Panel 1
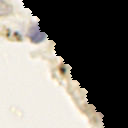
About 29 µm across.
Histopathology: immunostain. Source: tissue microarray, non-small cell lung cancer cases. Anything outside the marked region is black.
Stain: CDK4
Tissue: alveoli
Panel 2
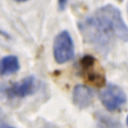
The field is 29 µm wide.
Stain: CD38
Tissue: alveoli
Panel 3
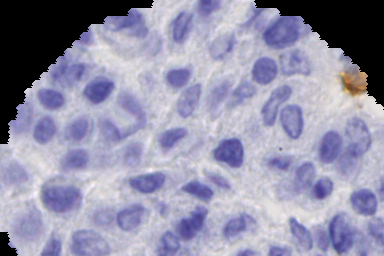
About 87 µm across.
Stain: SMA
Tissue: tumor
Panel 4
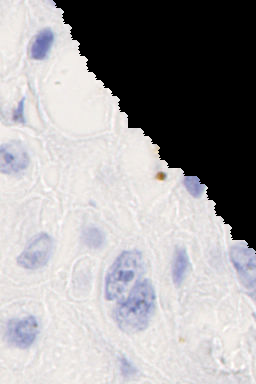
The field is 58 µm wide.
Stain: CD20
Tissue: tumor